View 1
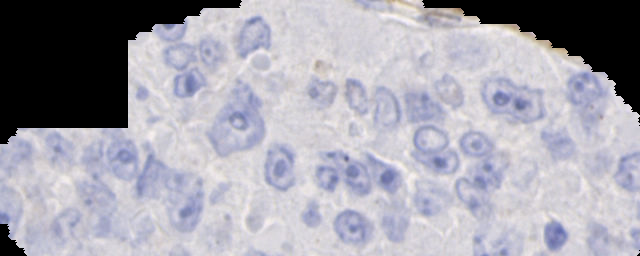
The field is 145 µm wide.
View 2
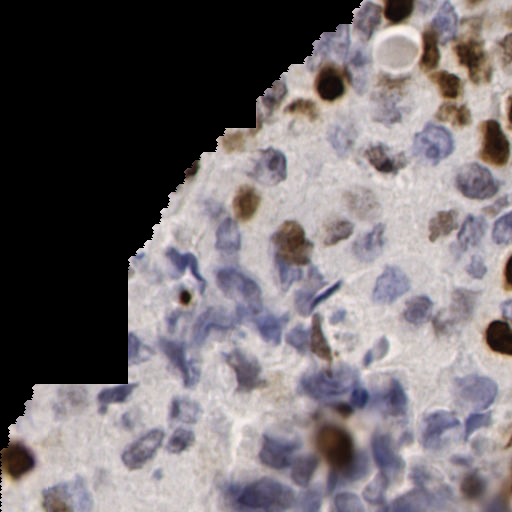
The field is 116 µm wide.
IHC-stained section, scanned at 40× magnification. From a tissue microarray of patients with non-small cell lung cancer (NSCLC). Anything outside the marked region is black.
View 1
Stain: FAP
Tissue: tumor
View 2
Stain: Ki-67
Tissue: tumor